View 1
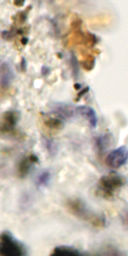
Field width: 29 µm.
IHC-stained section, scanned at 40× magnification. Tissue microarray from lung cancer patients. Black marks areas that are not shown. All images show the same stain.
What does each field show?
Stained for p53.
Alveoli.
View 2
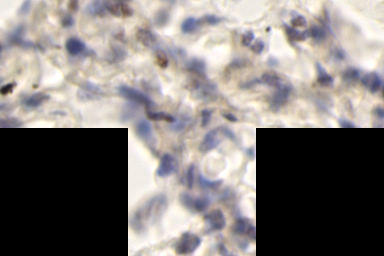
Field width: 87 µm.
Alveoli.
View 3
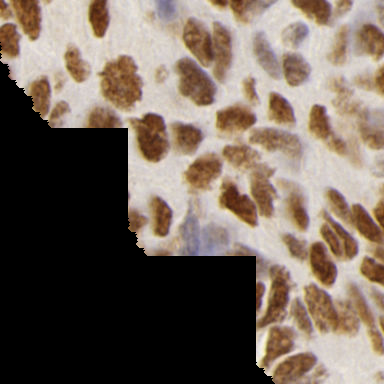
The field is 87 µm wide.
Tumor.
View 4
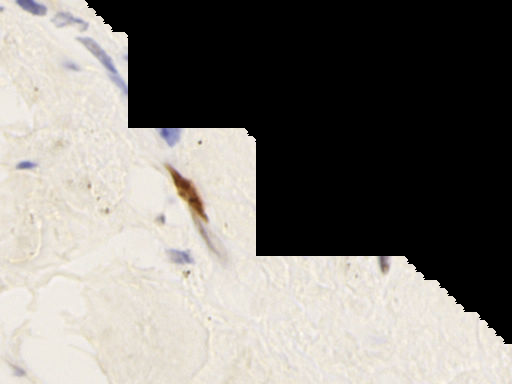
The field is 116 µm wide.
Stroma.